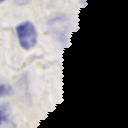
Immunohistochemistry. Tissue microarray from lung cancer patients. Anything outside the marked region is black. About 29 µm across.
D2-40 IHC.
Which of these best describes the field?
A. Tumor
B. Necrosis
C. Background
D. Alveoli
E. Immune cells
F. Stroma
D. Alveoli